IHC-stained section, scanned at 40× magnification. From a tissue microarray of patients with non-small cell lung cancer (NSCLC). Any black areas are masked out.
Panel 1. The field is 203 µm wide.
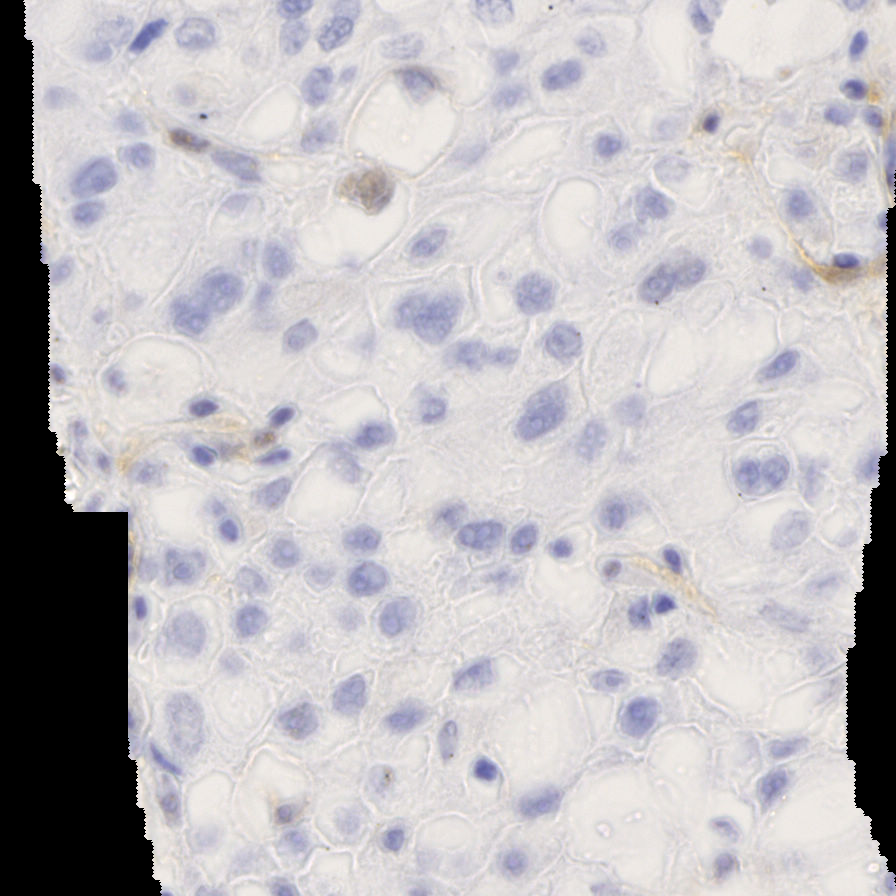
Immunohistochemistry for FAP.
The region was marked as tumor cells.
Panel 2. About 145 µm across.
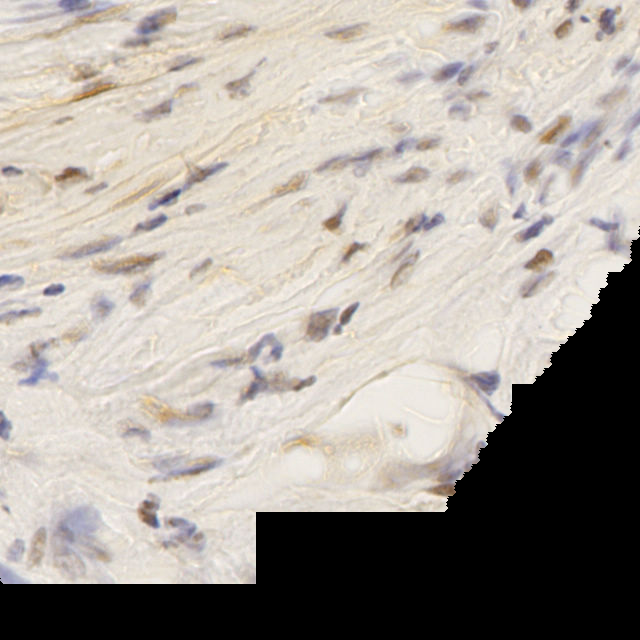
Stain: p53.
This field shows stromal tissue.
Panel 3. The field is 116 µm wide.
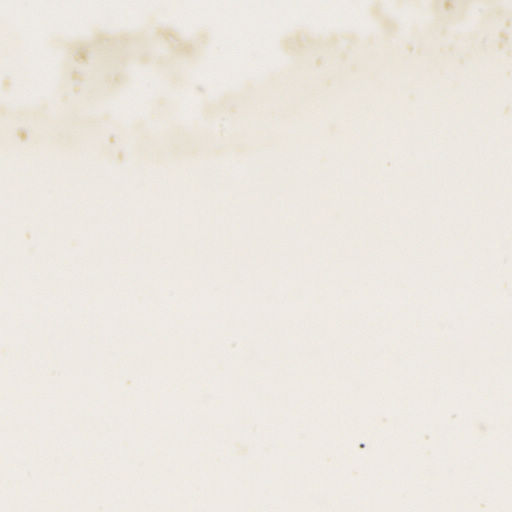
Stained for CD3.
Labeled "background".
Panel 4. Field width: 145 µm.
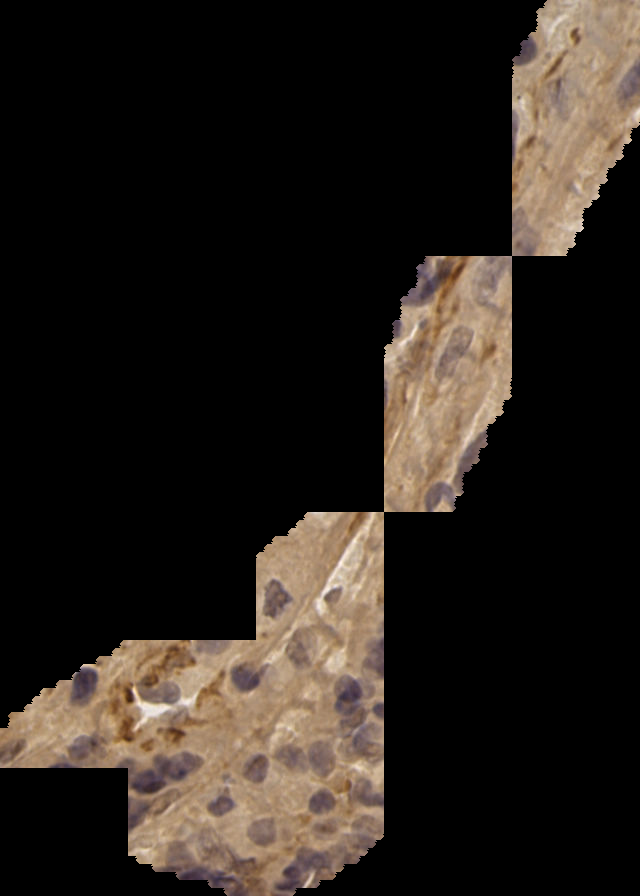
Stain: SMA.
Predominantly stromal tissue.